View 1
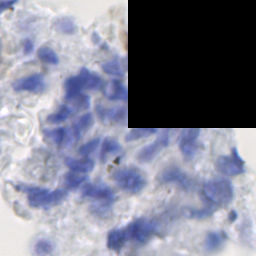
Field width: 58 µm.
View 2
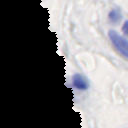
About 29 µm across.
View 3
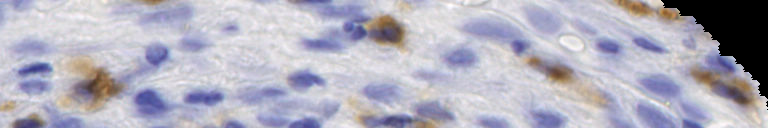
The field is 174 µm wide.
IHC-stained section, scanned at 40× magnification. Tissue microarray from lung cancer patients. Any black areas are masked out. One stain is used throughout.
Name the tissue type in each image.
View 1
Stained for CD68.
Alveoli.
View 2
Alveoli.
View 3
Stroma.